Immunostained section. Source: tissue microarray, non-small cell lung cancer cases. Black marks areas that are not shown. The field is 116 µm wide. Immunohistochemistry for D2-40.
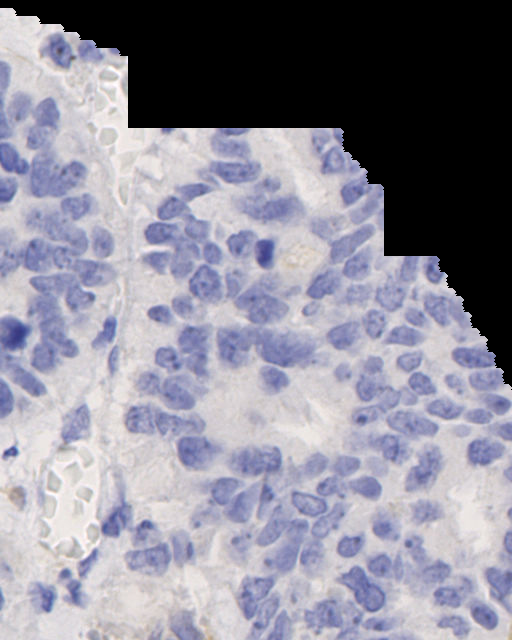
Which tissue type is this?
Tumor tissue.